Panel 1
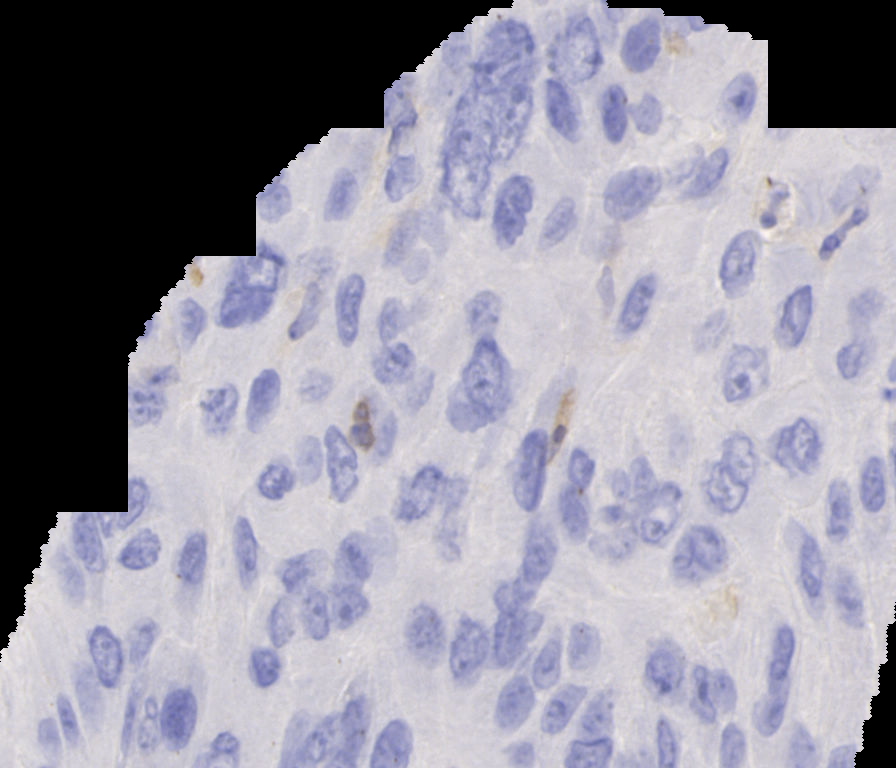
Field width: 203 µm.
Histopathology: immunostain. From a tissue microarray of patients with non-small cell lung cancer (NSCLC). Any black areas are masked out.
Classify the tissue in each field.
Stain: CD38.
Tumor tissue.
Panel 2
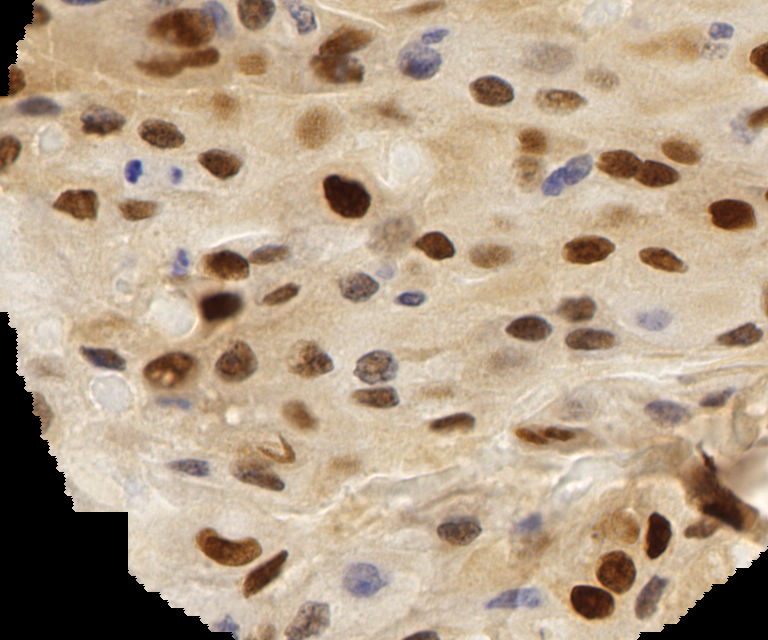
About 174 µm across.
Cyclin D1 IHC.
Tumor tissue.
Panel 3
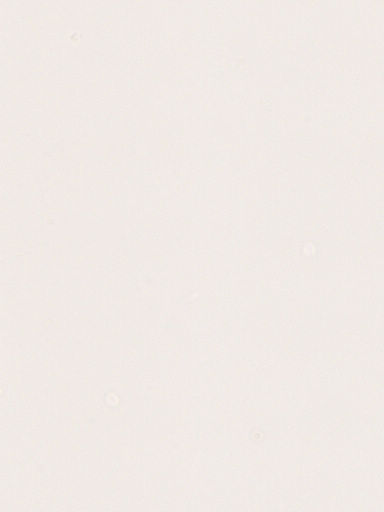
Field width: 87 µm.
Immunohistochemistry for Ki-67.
Background.